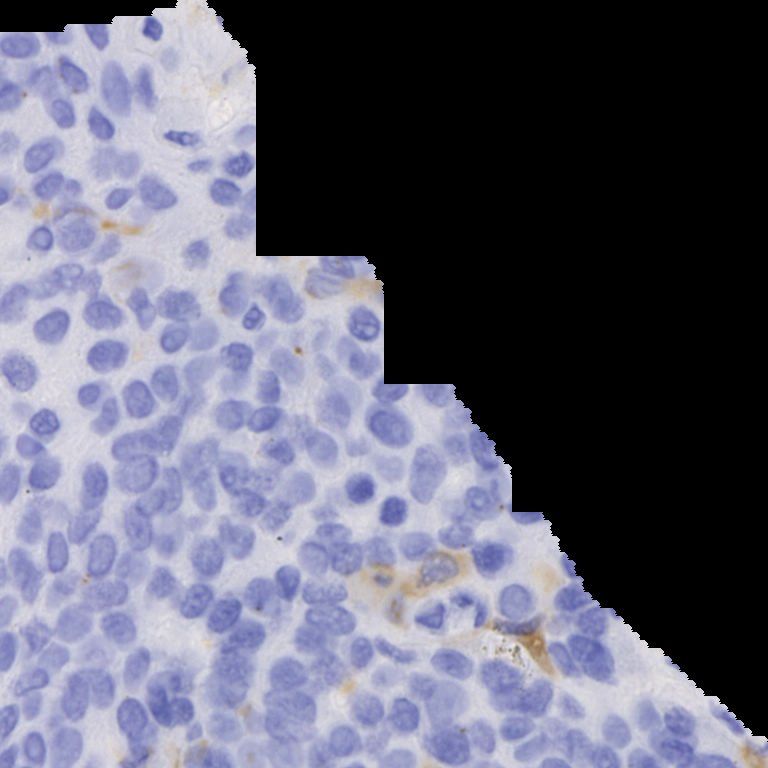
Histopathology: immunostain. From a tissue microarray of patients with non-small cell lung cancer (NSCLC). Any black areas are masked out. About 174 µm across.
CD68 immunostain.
Tissue type: tumor.